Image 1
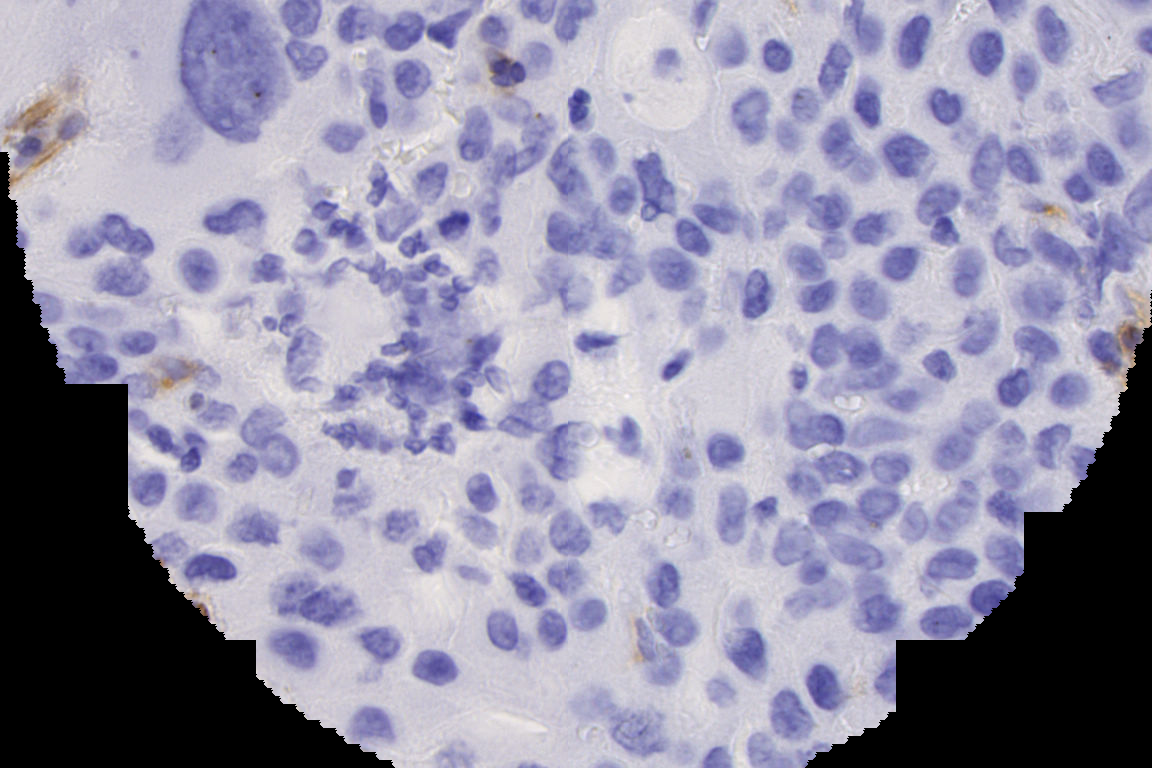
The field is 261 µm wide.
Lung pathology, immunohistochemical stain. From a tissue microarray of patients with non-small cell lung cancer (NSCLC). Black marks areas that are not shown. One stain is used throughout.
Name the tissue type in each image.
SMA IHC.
Tumor tissue.
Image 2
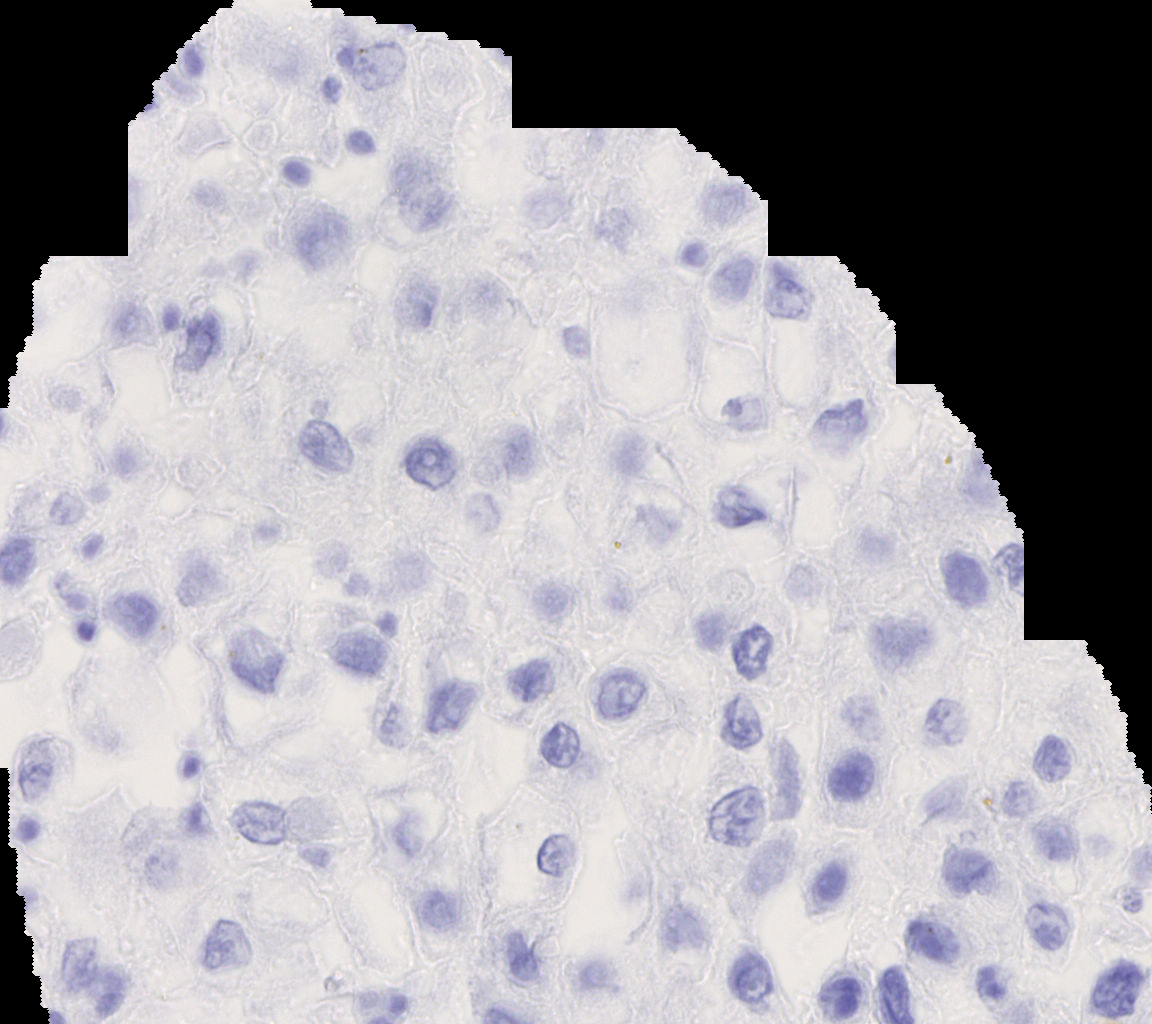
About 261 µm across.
Tumor tissue.